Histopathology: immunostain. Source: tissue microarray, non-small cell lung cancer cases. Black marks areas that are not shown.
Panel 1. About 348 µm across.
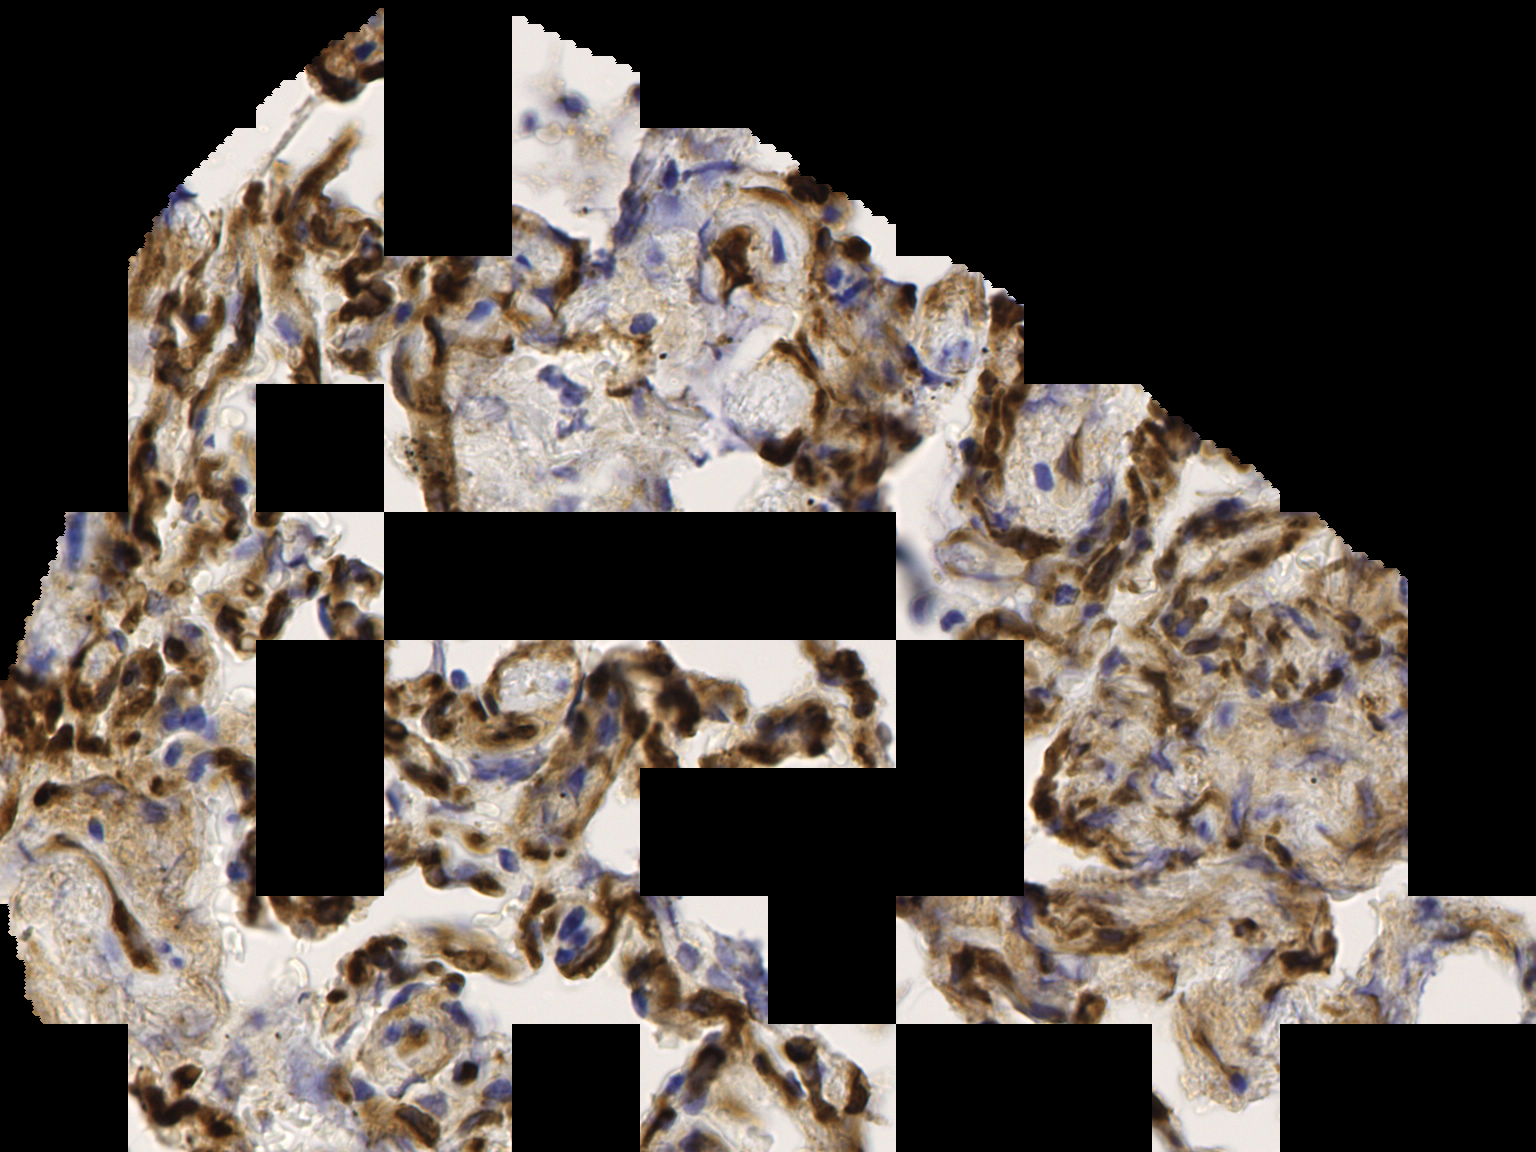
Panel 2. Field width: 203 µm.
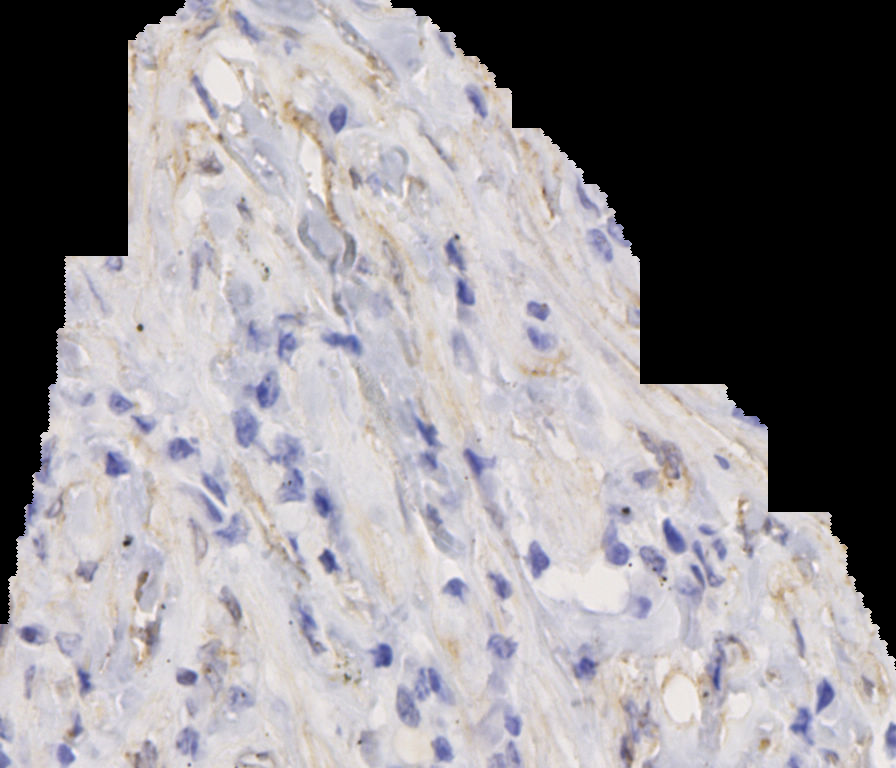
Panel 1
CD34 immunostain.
{"tissue": "alveoli"}
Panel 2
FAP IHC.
{"tissue": "stroma"}